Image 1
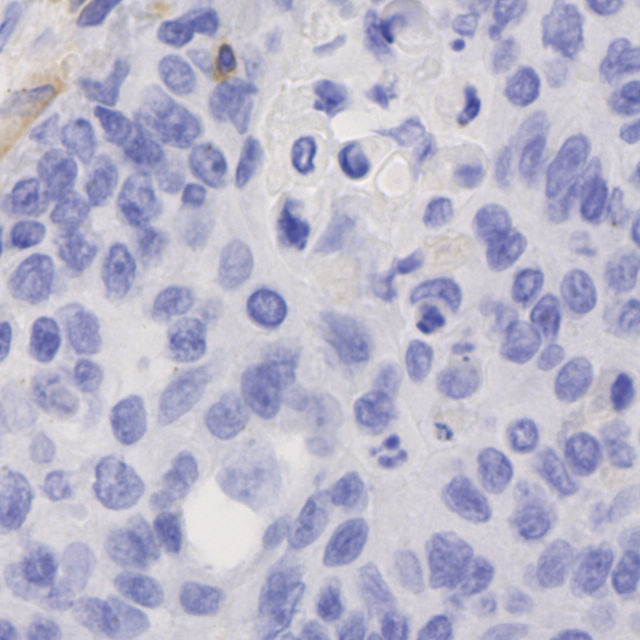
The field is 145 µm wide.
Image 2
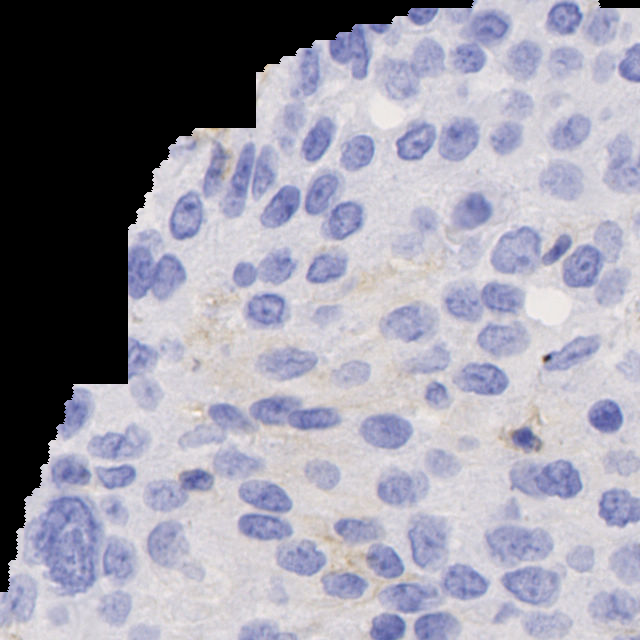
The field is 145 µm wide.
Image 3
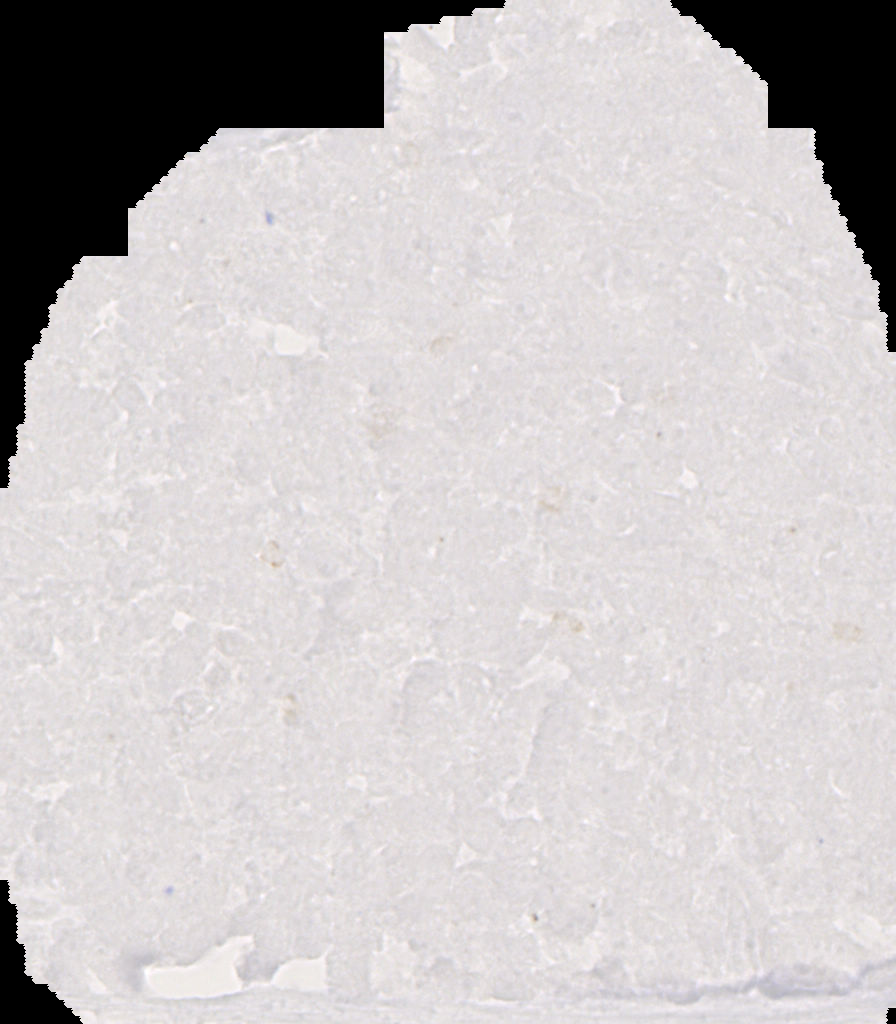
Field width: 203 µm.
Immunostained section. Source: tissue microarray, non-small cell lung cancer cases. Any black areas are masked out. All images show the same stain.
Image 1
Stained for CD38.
This field shows tumor.
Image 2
Predominantly tumor.
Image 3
Predominantly necrosis.